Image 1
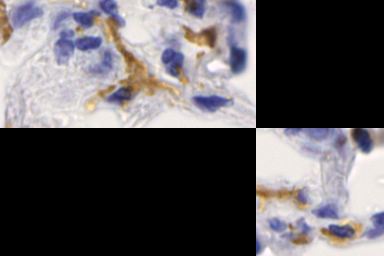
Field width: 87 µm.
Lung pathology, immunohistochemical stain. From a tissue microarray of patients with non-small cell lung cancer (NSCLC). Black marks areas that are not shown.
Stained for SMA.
The region was marked as alveolar tissue.
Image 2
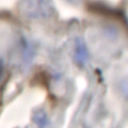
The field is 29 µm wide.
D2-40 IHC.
The field consists mainly of alveolar tissue.
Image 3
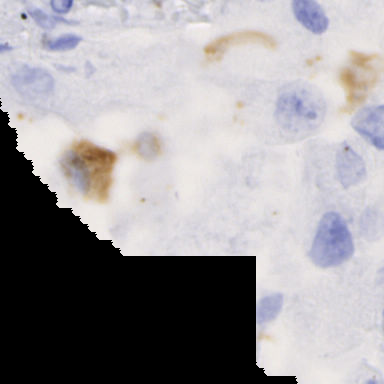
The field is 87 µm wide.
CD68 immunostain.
Predominantly tumor tissue.